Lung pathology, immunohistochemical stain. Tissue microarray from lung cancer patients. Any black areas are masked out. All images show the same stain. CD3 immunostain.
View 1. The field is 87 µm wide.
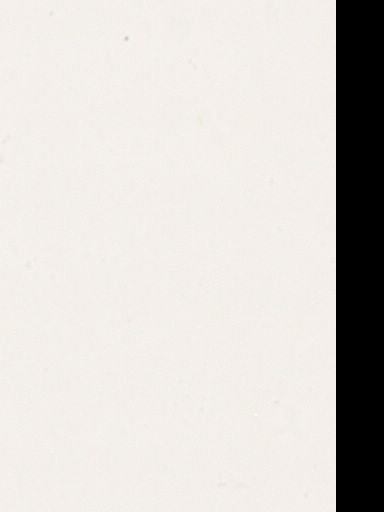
Tissue type: background.
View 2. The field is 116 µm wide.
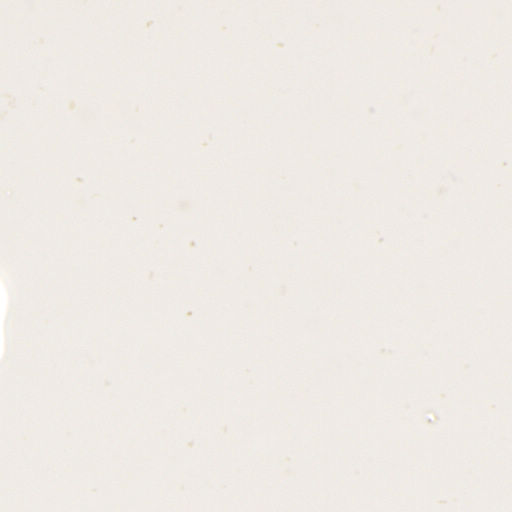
Background.
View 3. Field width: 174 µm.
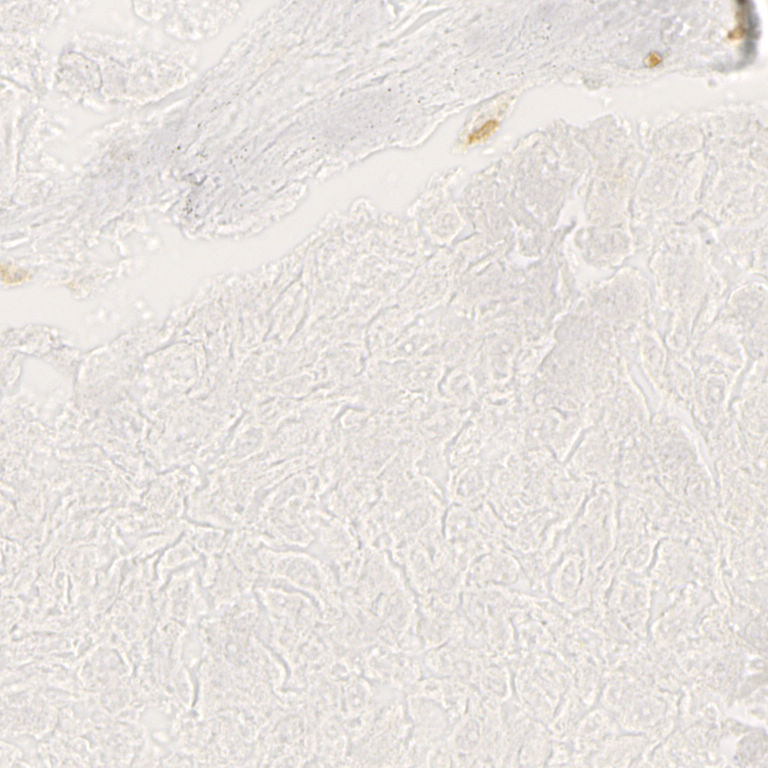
Tissue type: necrotic tissue.
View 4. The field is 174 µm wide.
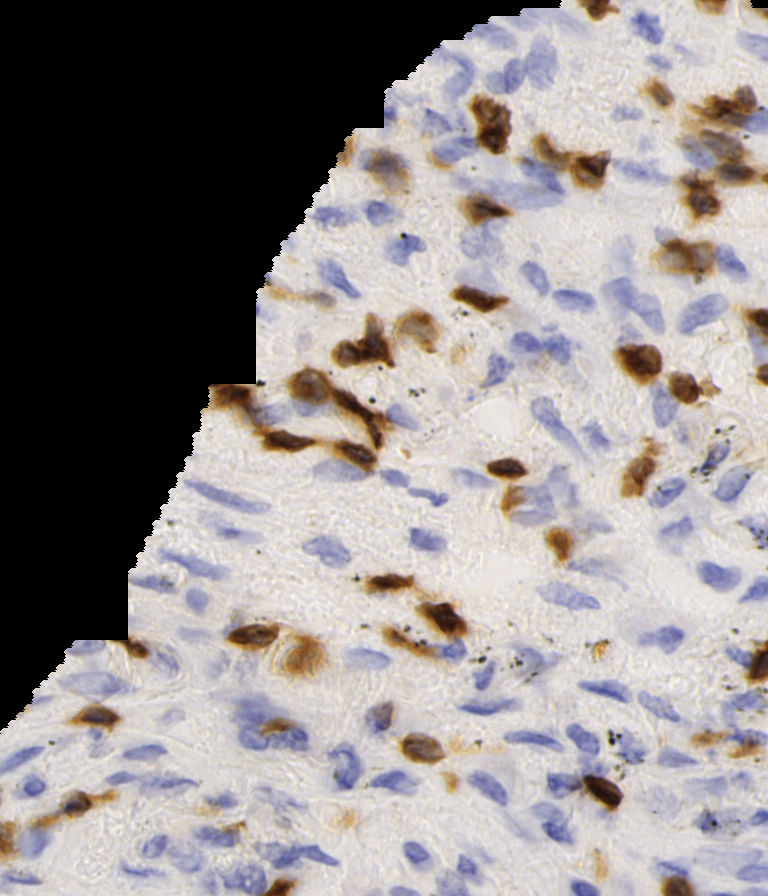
Immune cells.
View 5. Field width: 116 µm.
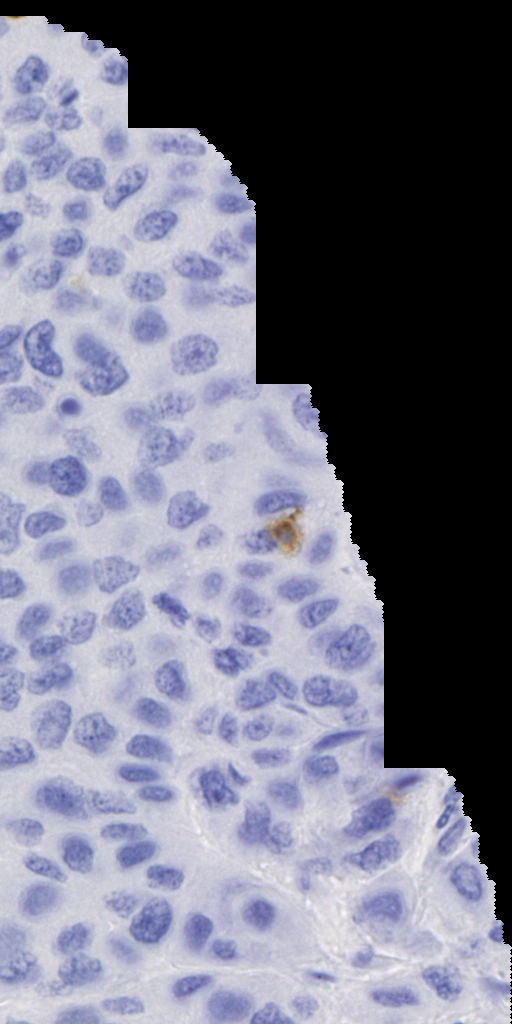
The region was marked as tumor tissue.
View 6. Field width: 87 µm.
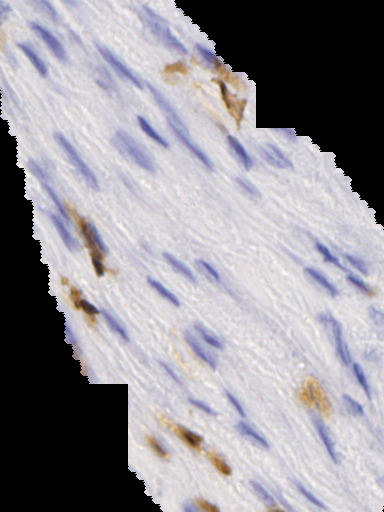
Stromal tissue.